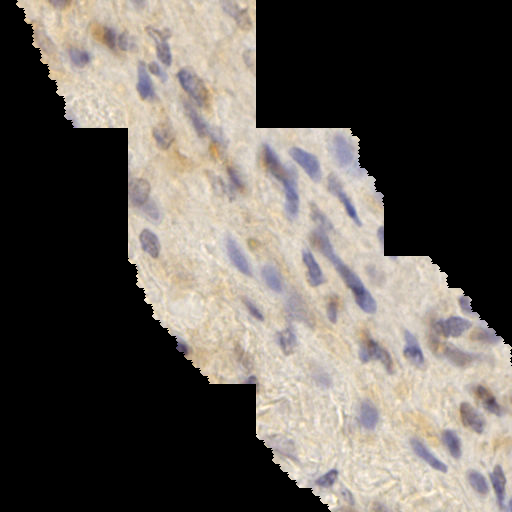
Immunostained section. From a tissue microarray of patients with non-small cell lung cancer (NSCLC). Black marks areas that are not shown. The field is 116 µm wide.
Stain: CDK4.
{"tissue": "stroma"}